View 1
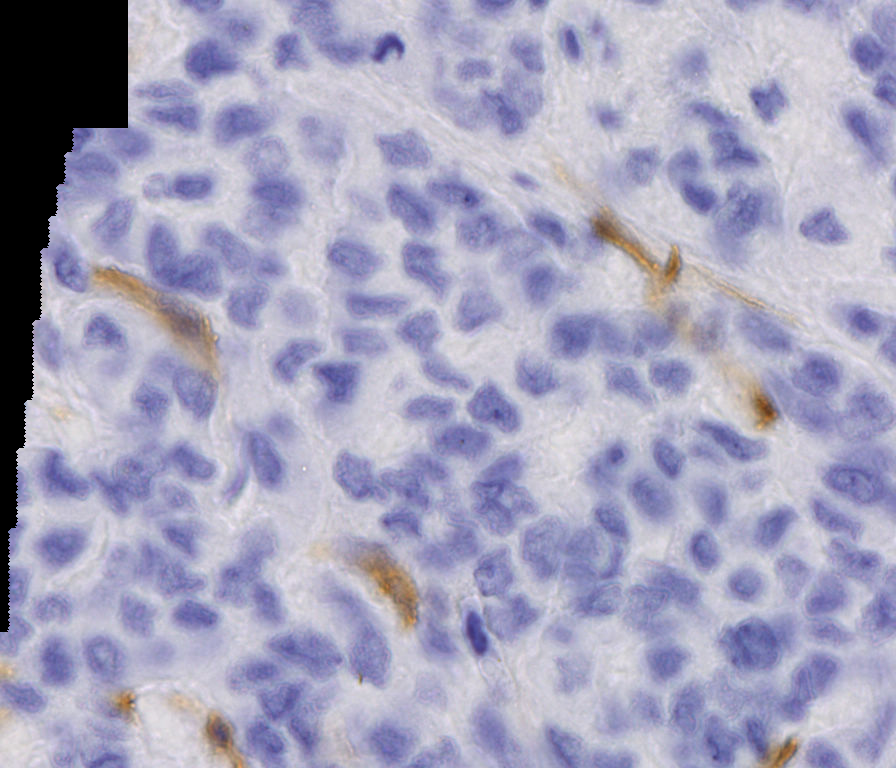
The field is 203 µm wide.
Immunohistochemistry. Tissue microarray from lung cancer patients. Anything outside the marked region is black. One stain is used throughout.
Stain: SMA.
The region was marked as tumor.
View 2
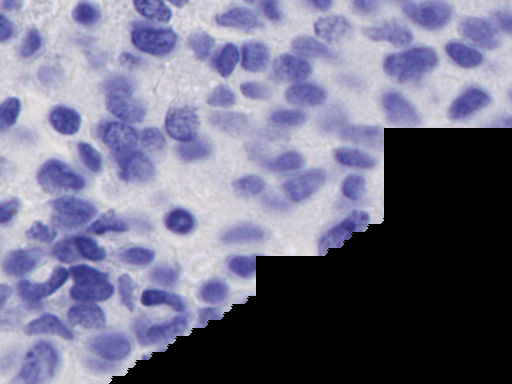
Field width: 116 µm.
Predominantly tumor.